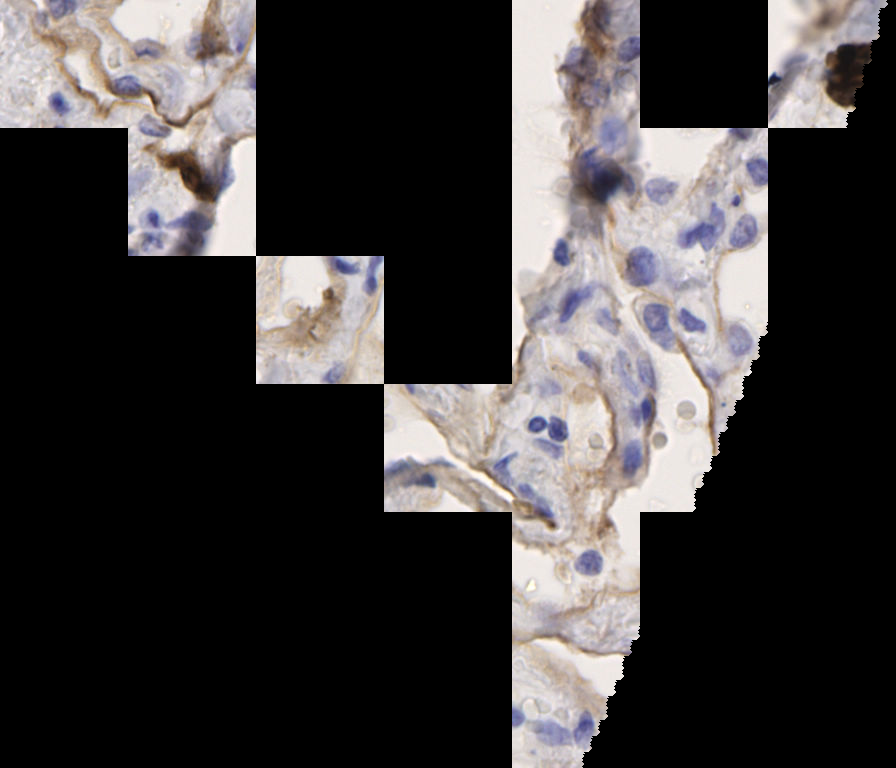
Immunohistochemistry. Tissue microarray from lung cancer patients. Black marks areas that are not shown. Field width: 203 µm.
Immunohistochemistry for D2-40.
This field shows alveolar tissue.